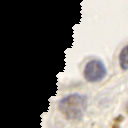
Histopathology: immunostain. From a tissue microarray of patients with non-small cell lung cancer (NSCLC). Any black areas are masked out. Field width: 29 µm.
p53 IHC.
Tissue type: alveoli.